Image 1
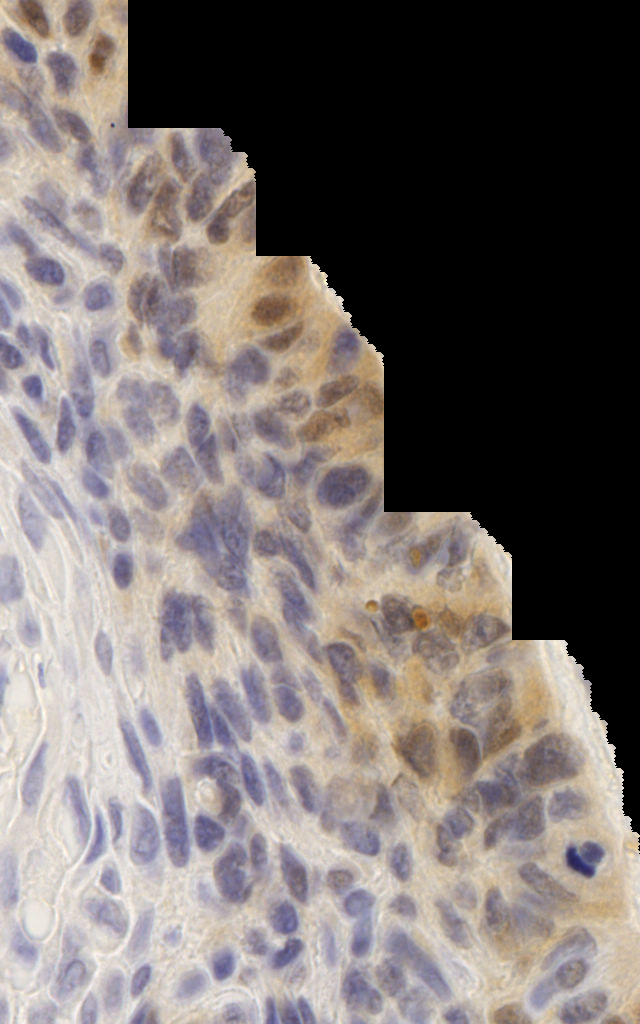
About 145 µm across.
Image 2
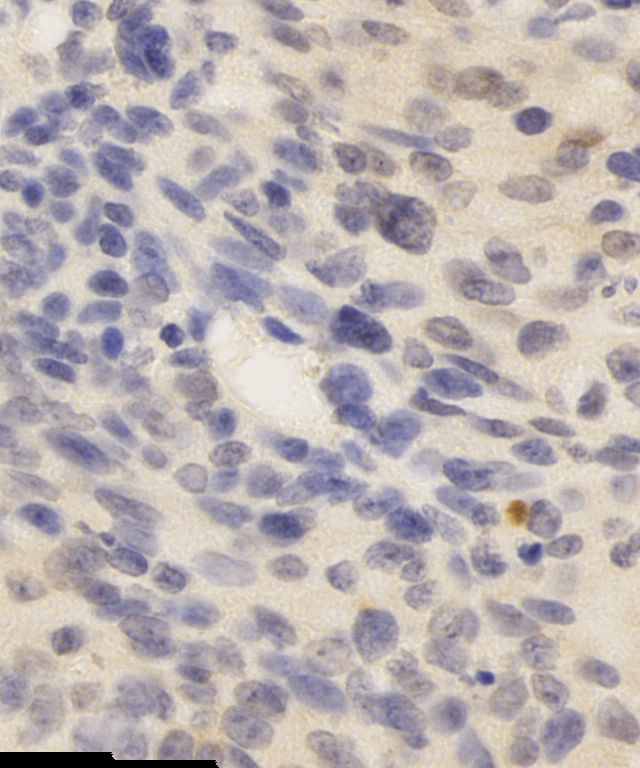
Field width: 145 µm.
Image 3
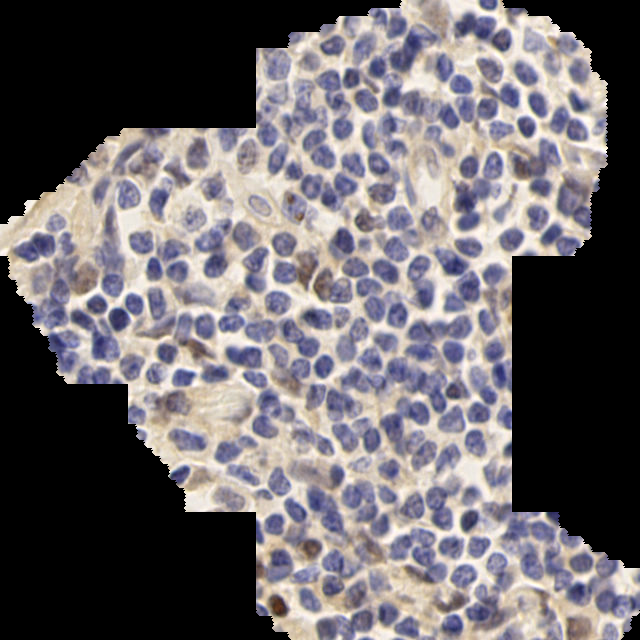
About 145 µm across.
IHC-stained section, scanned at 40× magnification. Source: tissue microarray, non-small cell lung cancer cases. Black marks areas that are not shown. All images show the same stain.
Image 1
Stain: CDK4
Tissue: tumor
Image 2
Tissue: tumor
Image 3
Tissue: immune cells